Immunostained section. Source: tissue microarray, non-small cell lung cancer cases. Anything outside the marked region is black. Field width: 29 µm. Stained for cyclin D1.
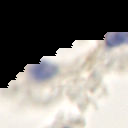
Predominantly alveolar tissue.